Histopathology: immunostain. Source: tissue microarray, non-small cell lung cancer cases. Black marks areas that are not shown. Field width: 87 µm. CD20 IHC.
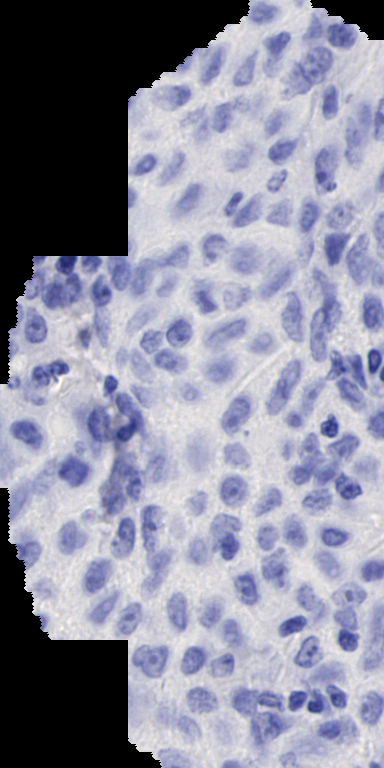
This field shows tumor.